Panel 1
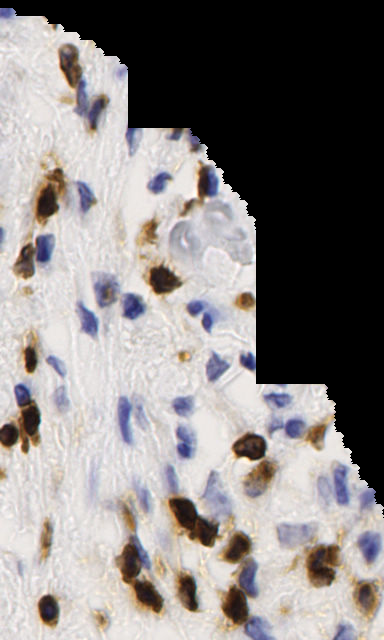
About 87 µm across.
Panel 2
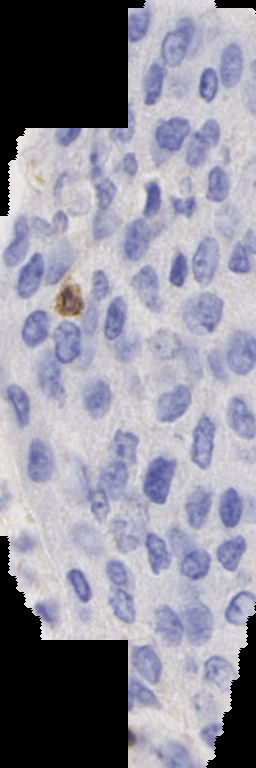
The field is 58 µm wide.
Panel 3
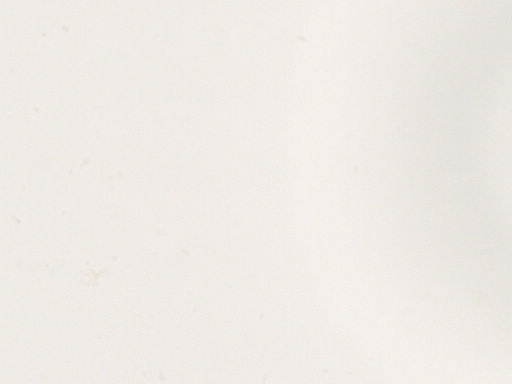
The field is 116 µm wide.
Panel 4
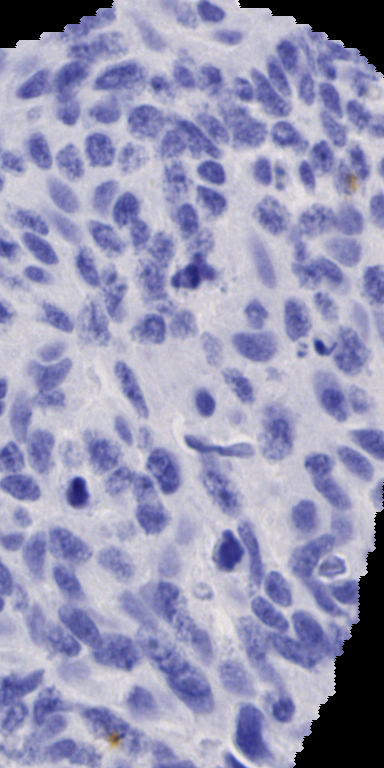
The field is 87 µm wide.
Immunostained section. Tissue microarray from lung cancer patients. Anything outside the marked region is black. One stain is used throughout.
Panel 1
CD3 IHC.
Stroma.
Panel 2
Tumor cells.
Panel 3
Tissue type: background.
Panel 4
This field shows tumor cells.